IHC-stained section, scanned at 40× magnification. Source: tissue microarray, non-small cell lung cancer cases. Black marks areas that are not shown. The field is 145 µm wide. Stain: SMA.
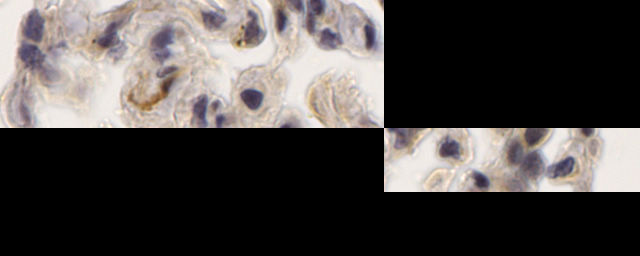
Tissue: alveoli